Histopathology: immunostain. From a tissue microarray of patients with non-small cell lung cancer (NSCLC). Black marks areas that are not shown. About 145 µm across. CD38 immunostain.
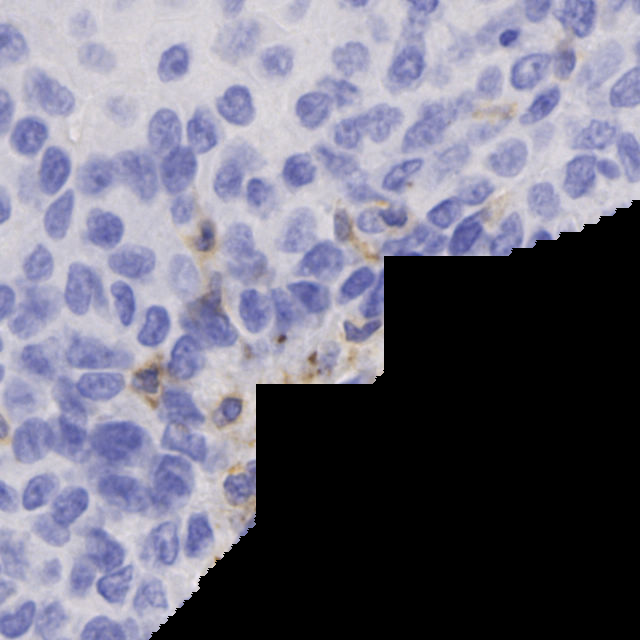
This field shows tumor tissue.